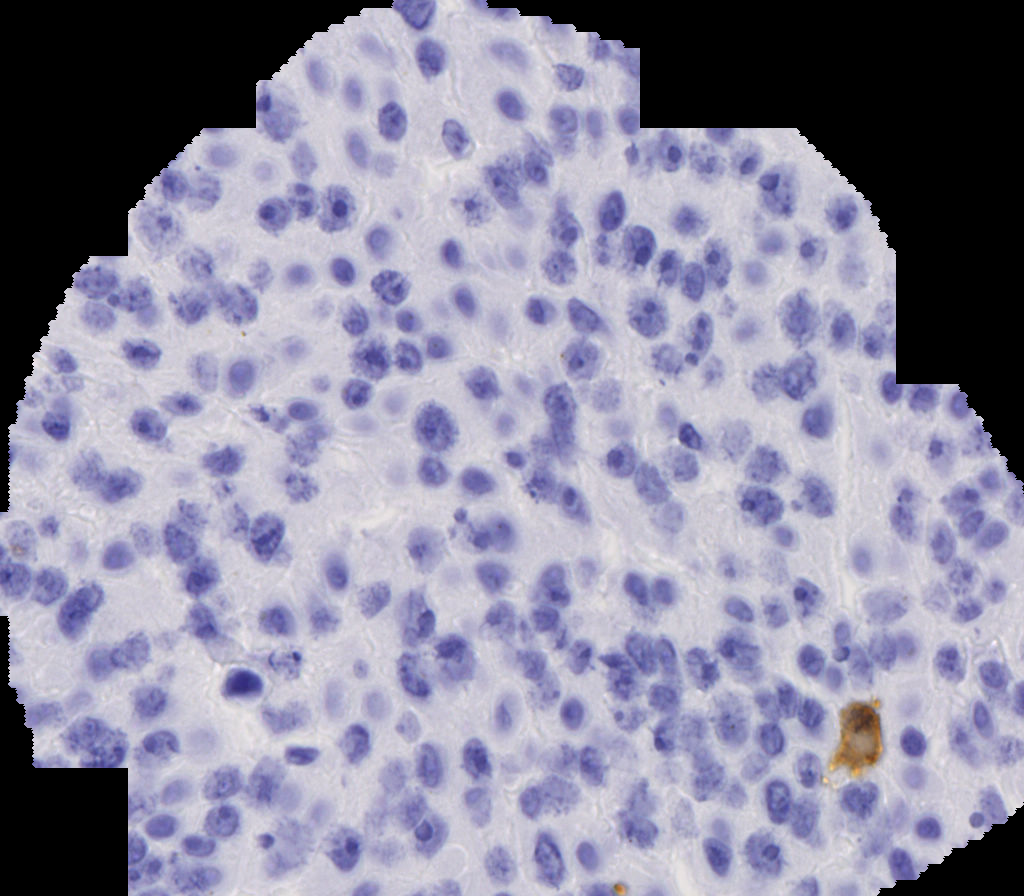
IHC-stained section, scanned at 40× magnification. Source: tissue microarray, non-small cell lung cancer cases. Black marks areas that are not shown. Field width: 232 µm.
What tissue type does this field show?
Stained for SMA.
Tumor cells.